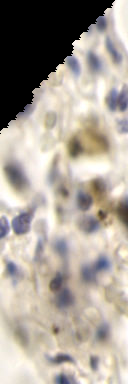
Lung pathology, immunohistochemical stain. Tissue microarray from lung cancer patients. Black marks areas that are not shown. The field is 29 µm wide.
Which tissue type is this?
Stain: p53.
Alveoli.